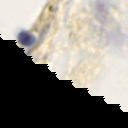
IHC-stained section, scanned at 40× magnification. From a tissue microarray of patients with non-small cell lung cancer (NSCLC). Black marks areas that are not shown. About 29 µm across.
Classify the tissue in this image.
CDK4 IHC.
Alveolar tissue.